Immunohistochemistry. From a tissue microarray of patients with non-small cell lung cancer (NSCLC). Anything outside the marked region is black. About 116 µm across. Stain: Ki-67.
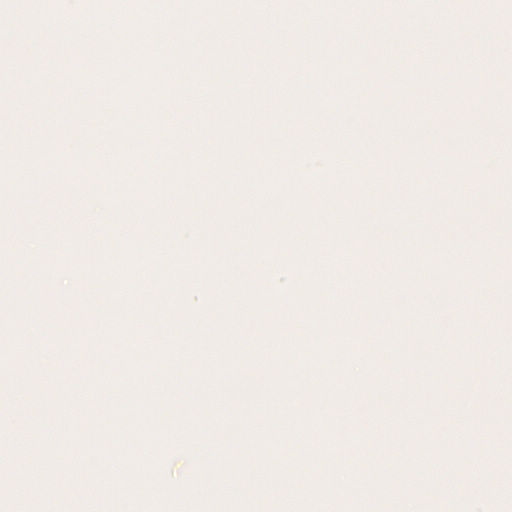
{"tissue": "background"}